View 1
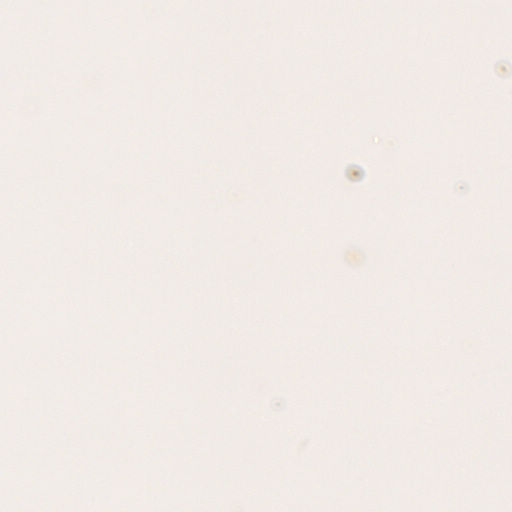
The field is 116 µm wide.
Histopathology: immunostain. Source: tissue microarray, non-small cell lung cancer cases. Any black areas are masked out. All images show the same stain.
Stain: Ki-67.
Background.
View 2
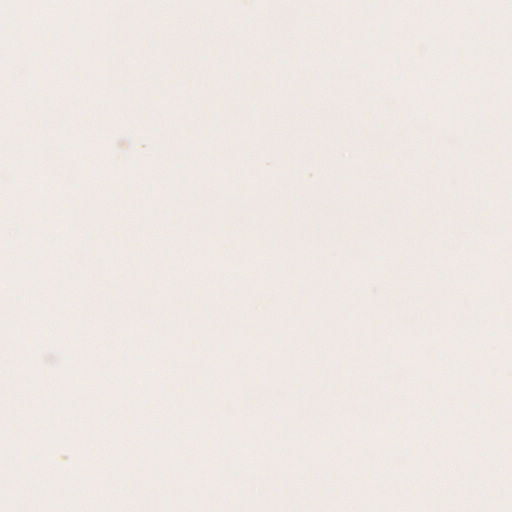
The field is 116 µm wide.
Labeled "background".